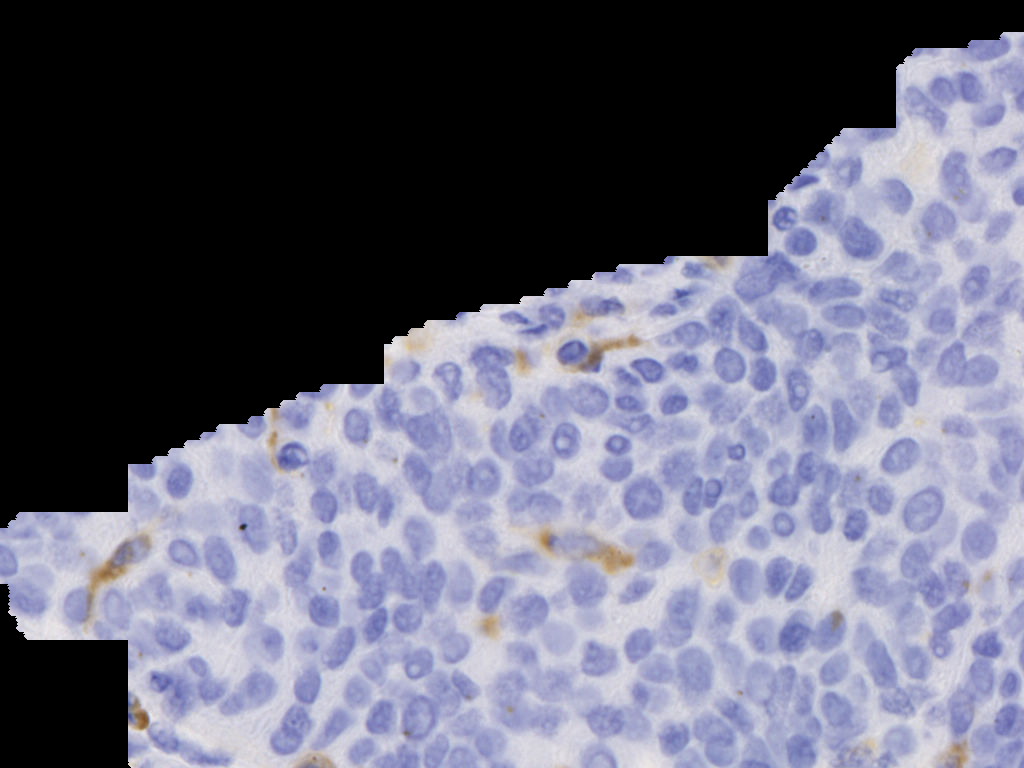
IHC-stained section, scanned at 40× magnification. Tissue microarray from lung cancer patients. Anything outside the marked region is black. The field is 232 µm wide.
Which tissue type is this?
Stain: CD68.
Tumor.